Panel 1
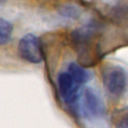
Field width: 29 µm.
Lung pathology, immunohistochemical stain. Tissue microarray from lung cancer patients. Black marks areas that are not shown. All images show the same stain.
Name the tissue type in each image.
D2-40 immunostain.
Alveoli.
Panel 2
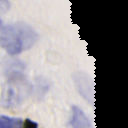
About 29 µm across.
Alveoli.